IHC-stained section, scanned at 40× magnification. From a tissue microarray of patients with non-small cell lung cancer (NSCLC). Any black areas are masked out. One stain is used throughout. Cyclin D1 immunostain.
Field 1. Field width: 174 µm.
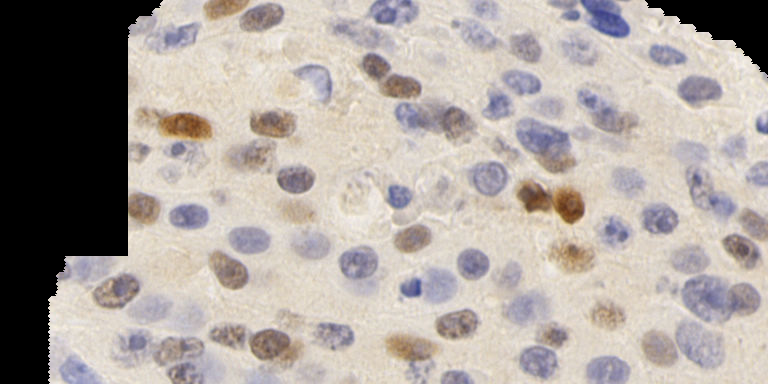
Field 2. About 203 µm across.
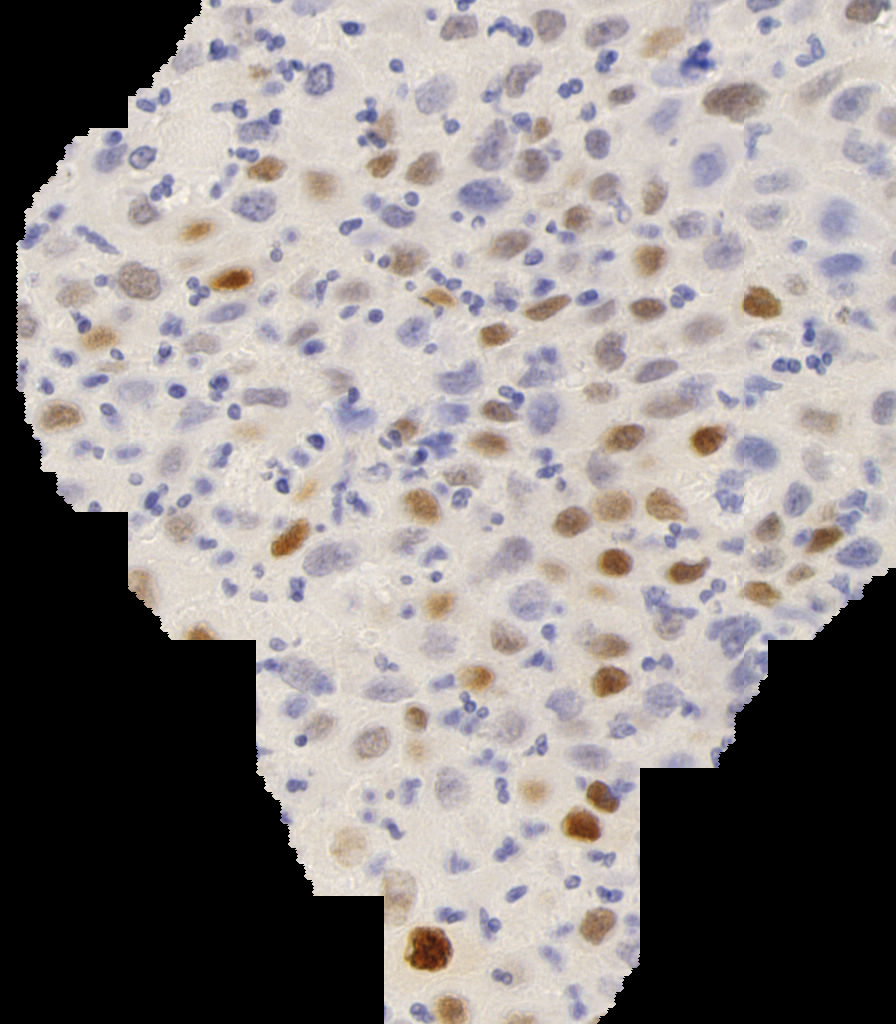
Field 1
Tumor tissue.
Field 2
Tissue type: tumor tissue.